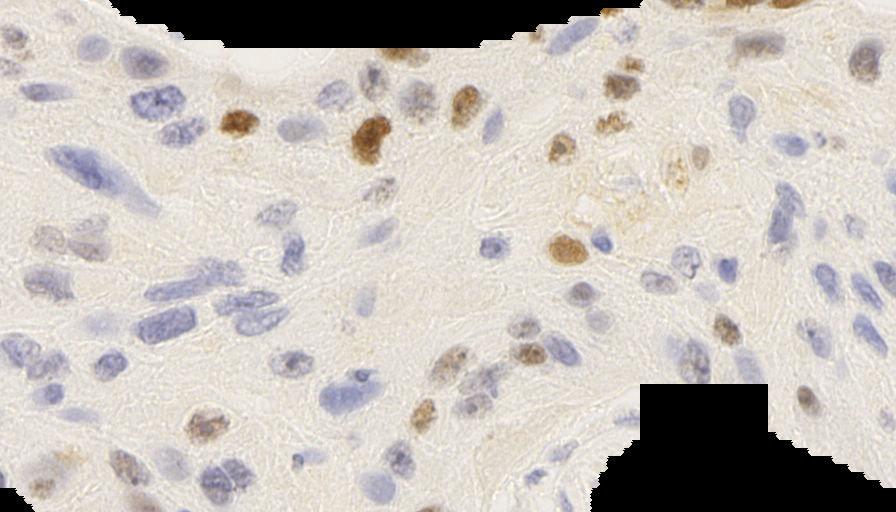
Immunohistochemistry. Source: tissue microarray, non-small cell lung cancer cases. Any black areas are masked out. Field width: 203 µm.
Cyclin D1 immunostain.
This field shows tumor tissue.